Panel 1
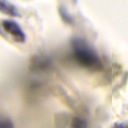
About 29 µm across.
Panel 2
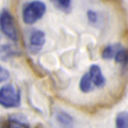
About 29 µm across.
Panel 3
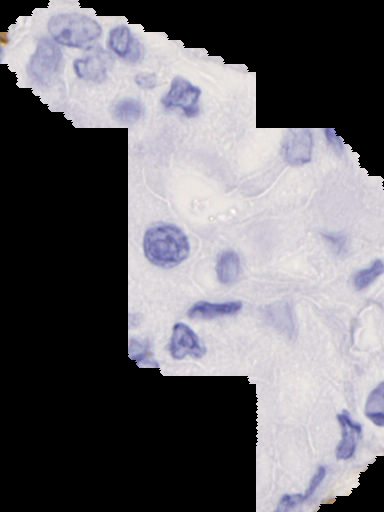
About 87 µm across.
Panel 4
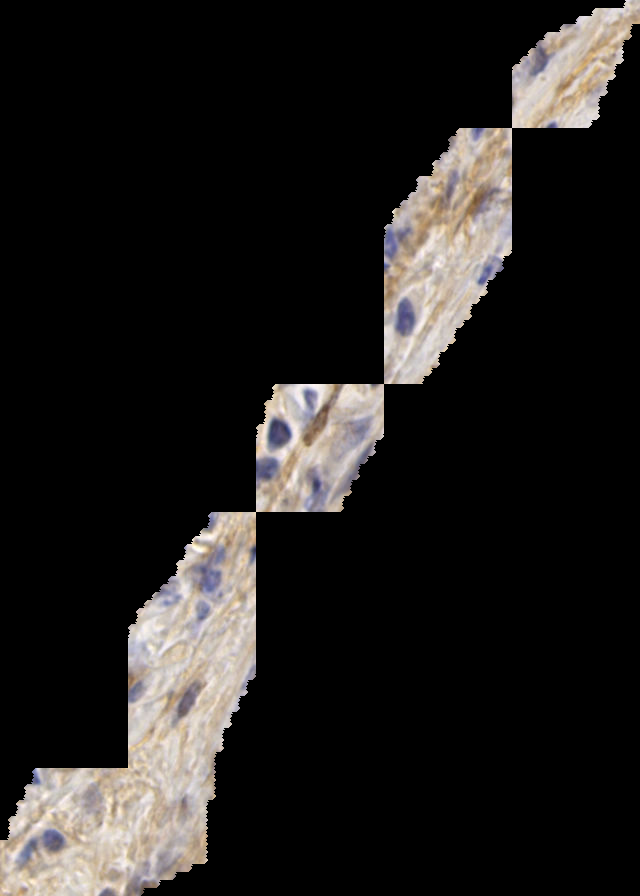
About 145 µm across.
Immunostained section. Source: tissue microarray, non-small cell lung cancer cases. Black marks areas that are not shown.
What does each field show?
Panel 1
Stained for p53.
Alveoli.
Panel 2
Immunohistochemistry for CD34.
Alveoli.
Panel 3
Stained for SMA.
Tumor cells.
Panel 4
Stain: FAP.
Stroma.